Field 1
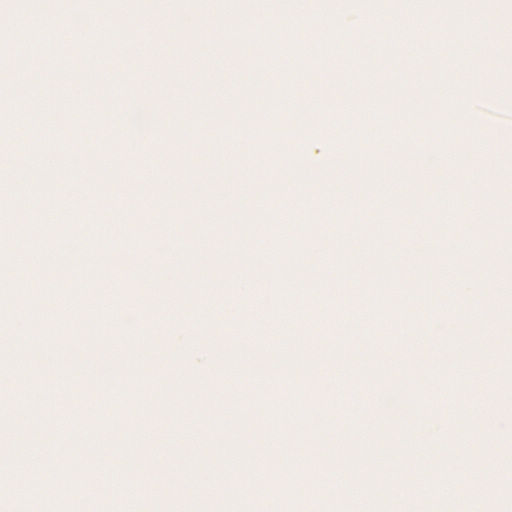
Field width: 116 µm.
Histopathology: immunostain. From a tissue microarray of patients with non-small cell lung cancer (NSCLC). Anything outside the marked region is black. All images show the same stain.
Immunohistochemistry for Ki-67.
Background.
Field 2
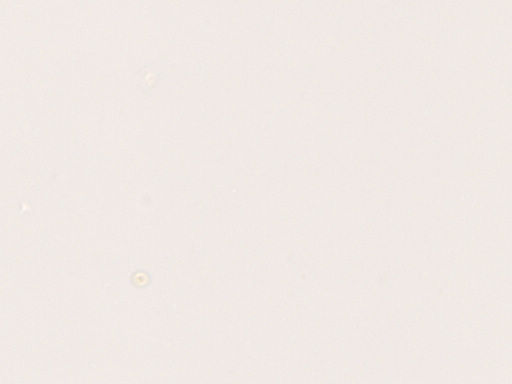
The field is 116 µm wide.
Tissue type: background.
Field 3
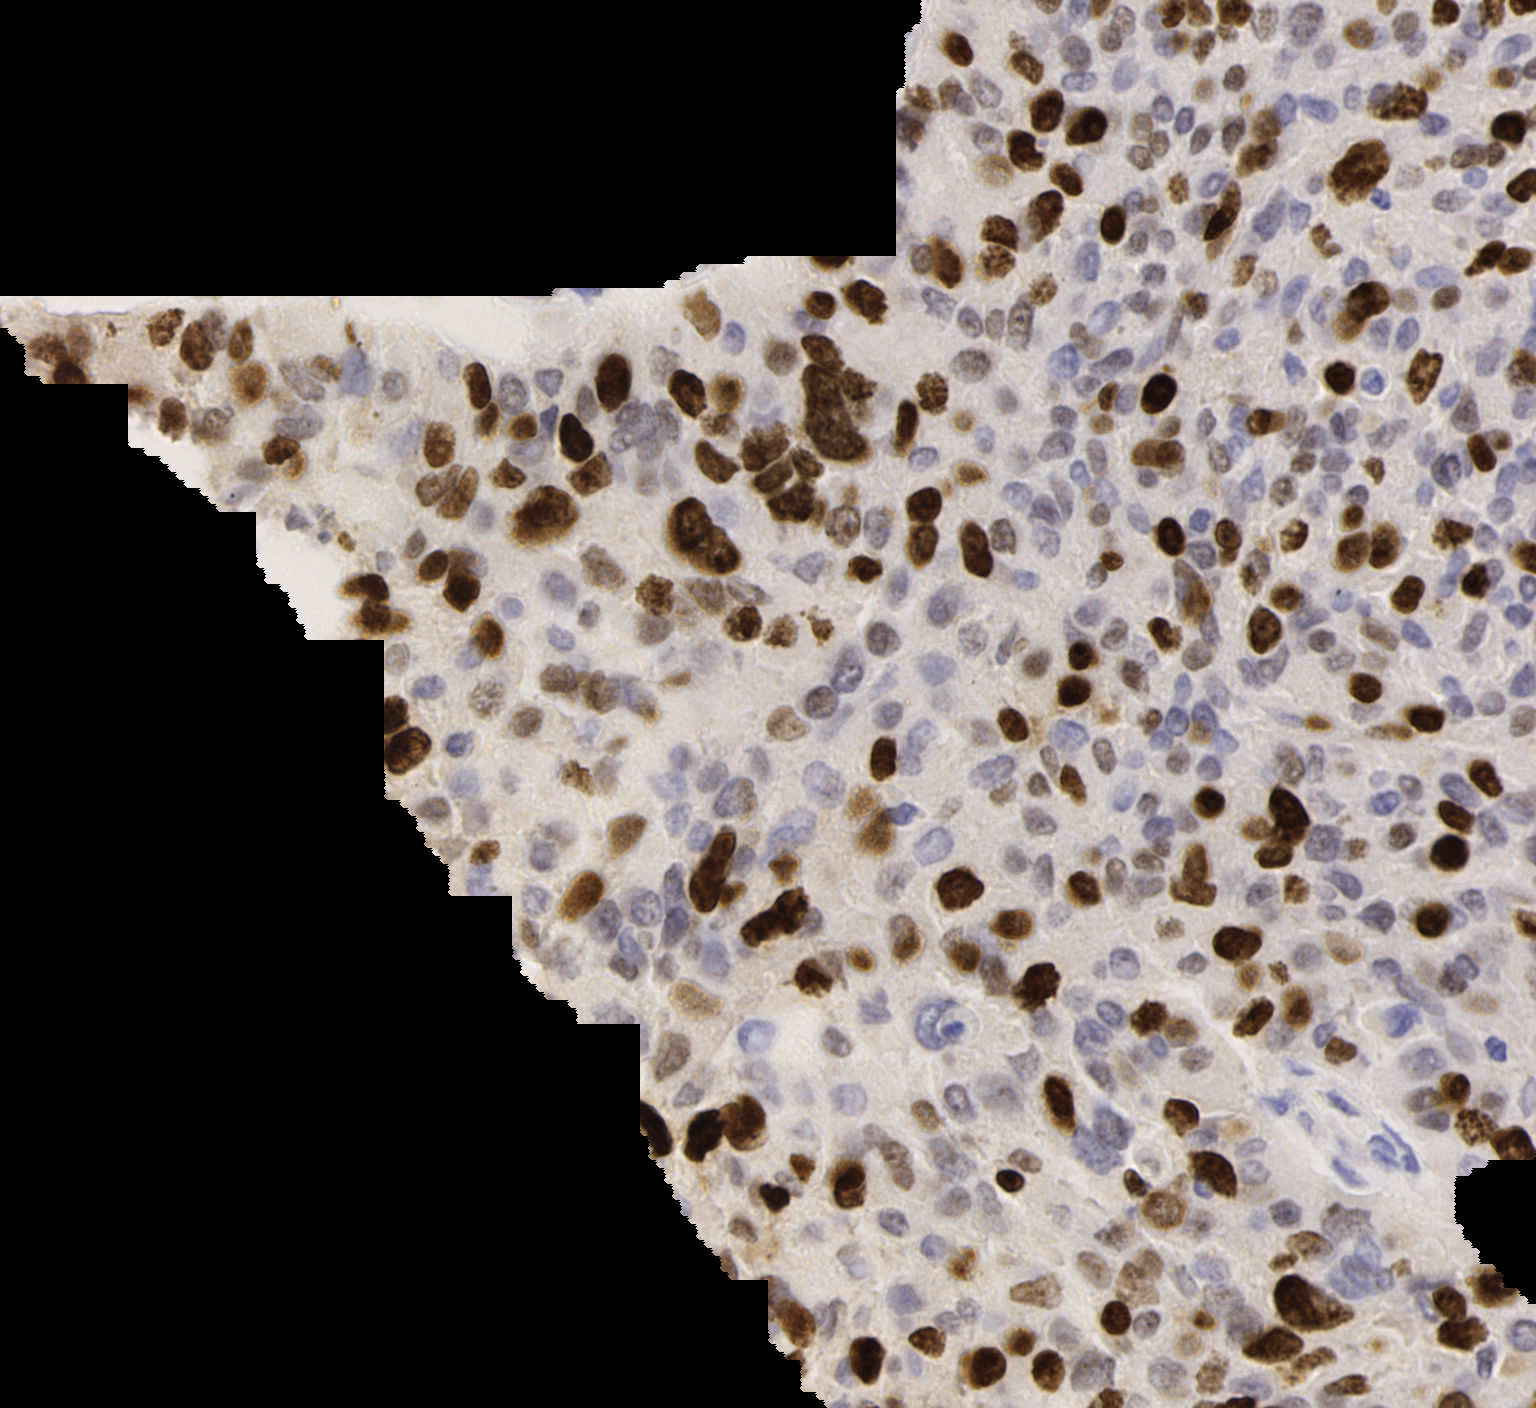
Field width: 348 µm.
The field consists mainly of tumor tissue.